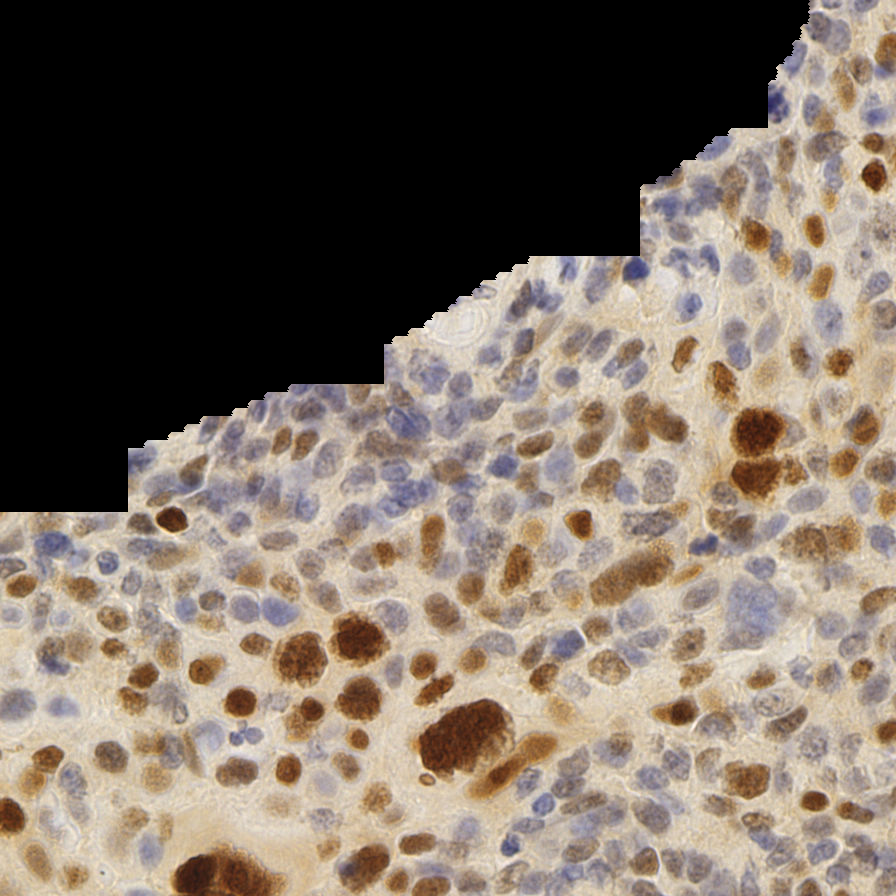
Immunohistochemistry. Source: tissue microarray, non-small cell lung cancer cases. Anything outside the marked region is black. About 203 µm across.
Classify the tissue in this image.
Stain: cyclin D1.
Tumor.